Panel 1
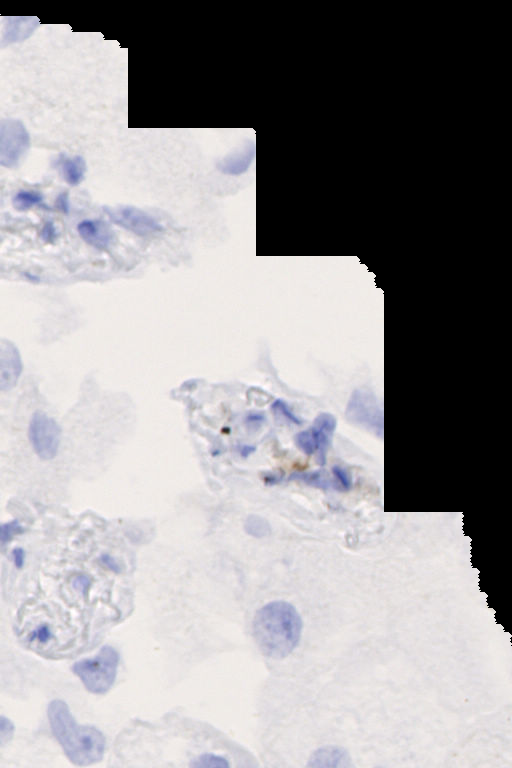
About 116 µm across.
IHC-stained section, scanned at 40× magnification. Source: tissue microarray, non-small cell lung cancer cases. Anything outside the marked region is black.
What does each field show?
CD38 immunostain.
Tumor.
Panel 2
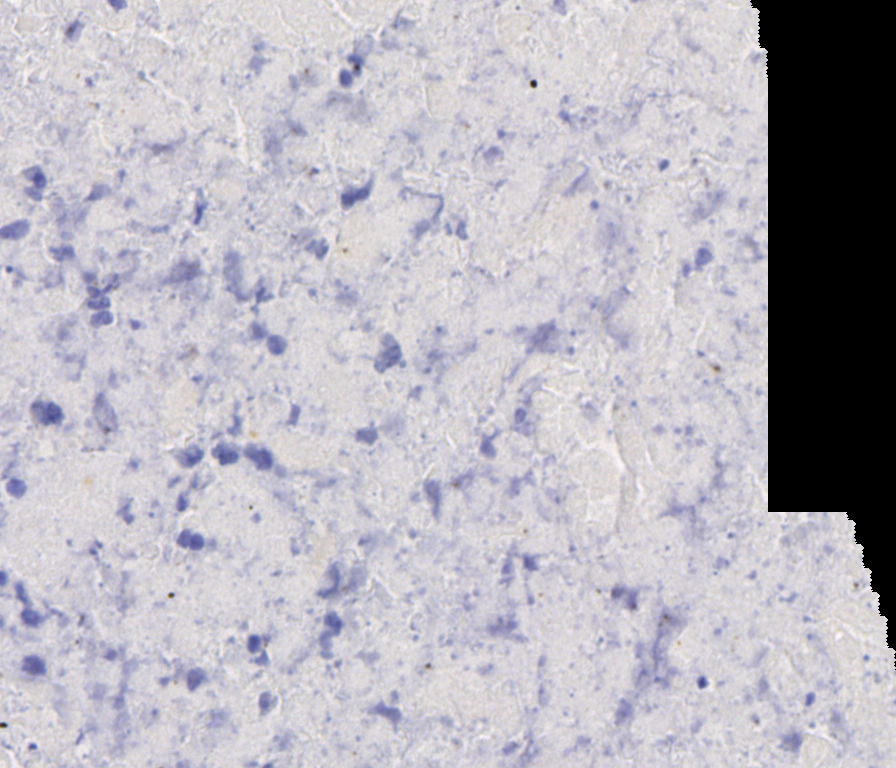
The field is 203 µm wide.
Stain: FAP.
Necrosis.